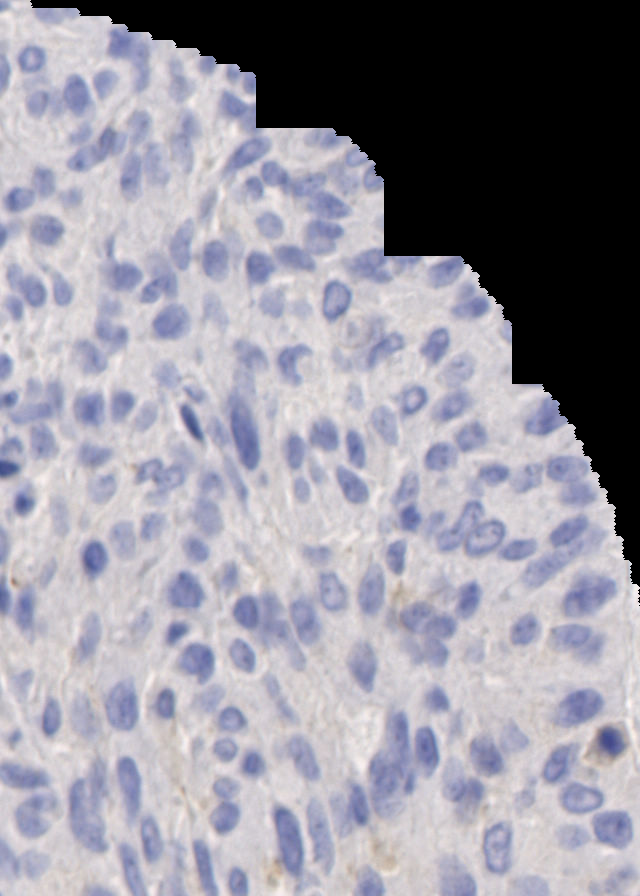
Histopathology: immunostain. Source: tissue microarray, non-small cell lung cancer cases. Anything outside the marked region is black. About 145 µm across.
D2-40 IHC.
The region was marked as tumor.